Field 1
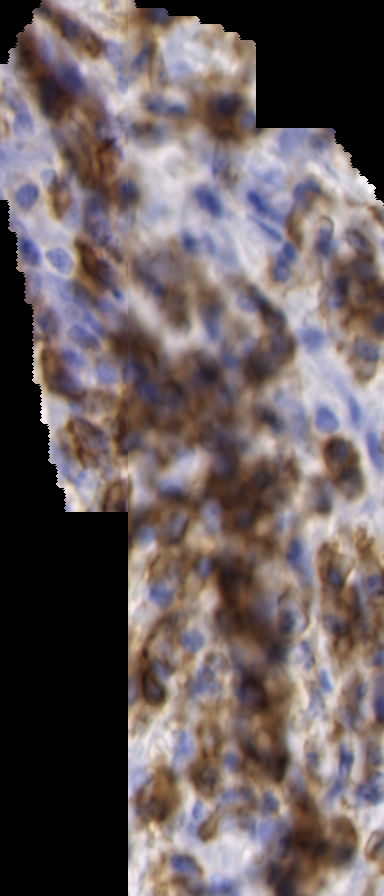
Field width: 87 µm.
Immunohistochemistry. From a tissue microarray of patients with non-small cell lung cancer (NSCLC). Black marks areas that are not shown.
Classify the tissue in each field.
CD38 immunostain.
Immune cells.
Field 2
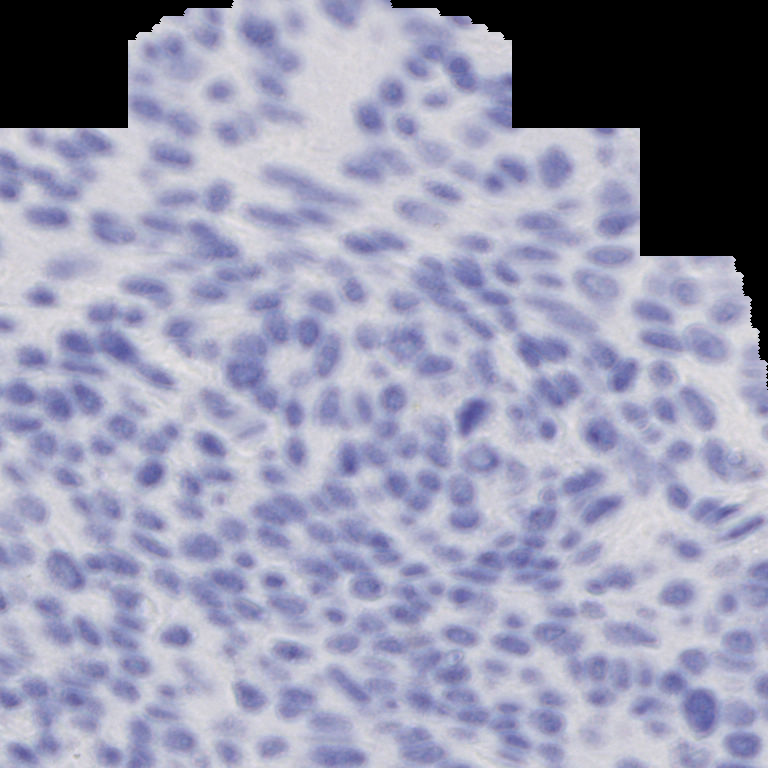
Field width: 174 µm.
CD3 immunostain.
Tumor cells.